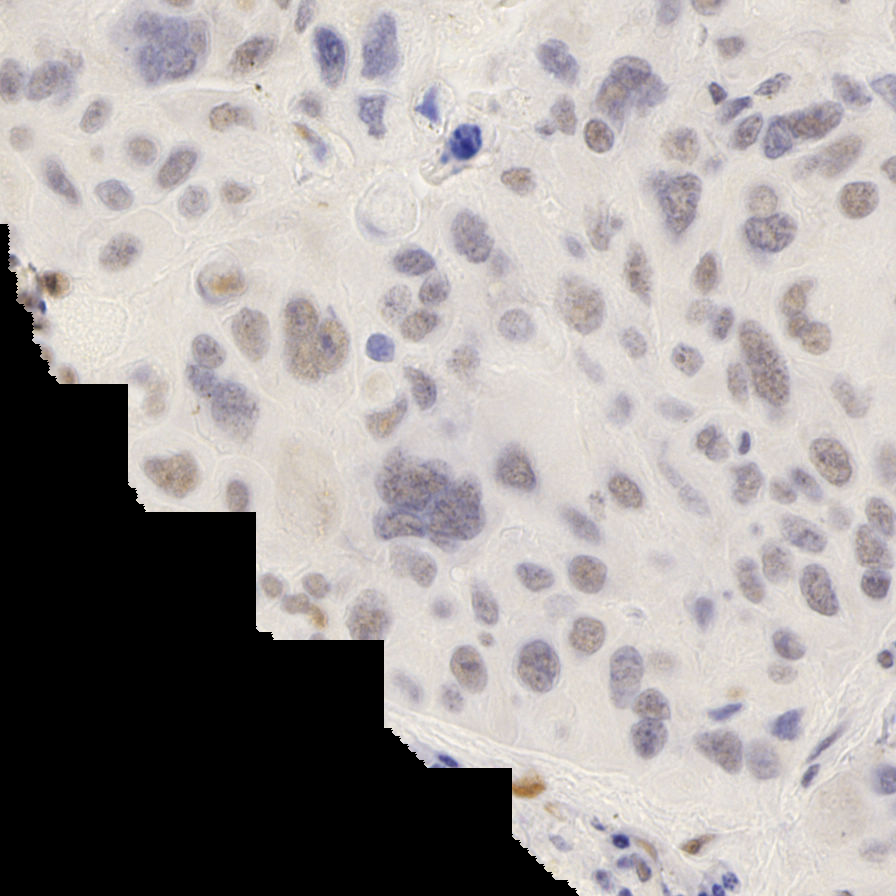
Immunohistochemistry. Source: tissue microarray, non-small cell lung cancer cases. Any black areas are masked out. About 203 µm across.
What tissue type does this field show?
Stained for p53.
Tumor.